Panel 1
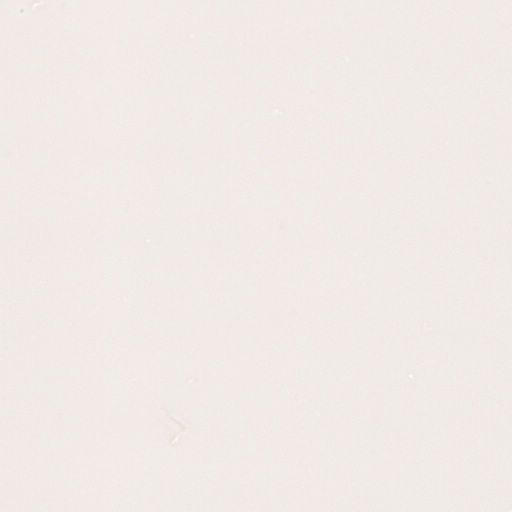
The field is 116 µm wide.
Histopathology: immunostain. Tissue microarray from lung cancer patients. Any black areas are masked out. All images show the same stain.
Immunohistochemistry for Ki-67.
Background.
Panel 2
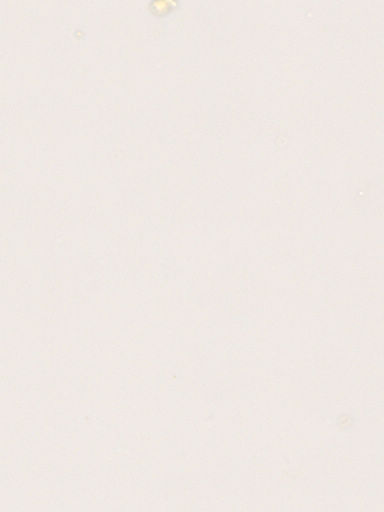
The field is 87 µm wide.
Tissue type: background.
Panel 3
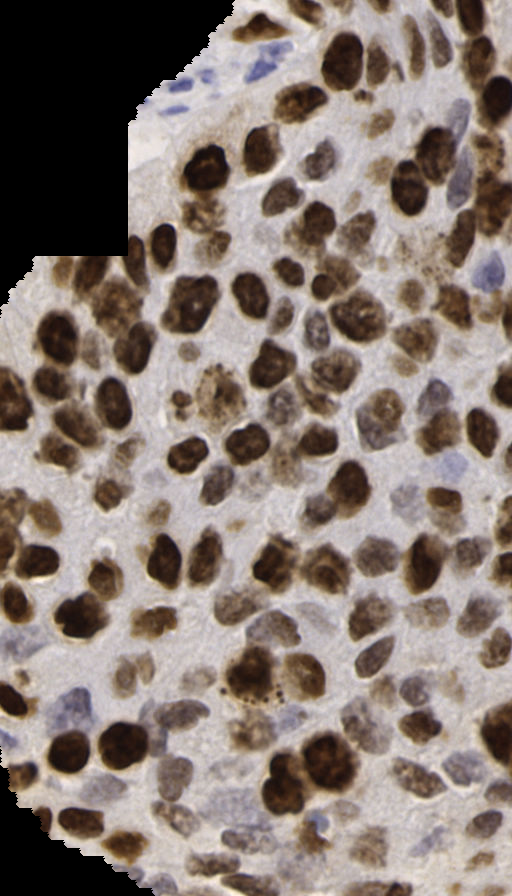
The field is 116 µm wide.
The field consists mainly of tumor cells.
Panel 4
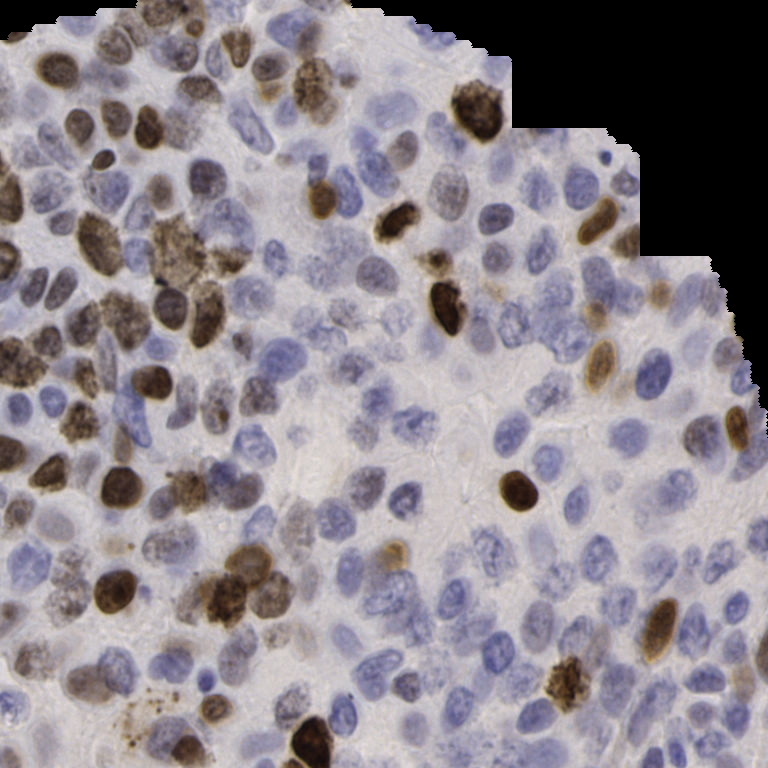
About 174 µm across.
Tissue type: tumor cells.